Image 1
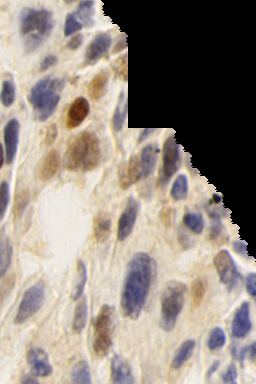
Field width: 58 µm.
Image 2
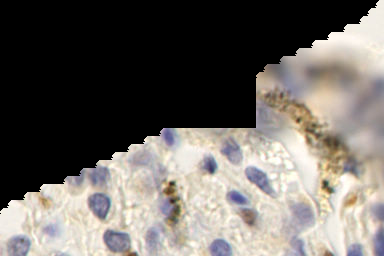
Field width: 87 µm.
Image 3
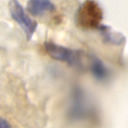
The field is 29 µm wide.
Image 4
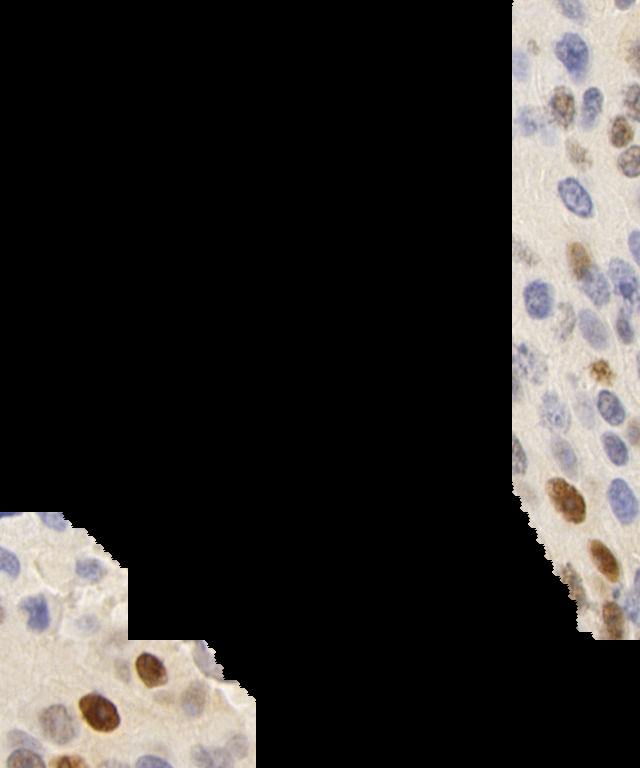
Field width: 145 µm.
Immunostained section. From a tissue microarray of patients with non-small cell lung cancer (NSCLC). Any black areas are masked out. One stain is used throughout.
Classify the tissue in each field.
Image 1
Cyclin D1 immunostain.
Tumor tissue.
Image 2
Alveolar tissue.
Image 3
Alveolar tissue.
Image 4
Tumor tissue.